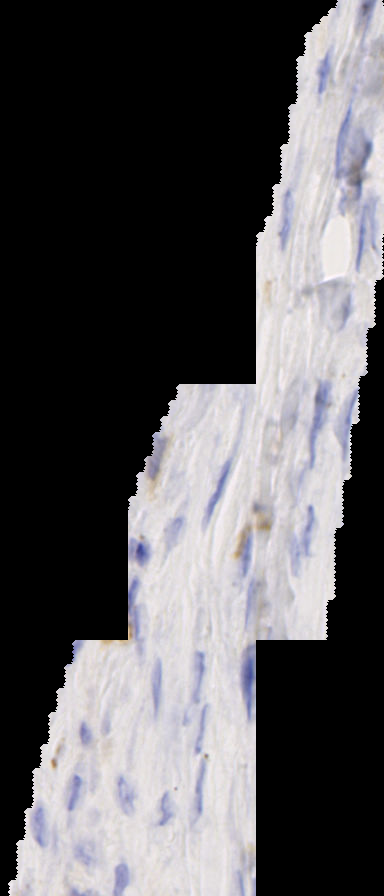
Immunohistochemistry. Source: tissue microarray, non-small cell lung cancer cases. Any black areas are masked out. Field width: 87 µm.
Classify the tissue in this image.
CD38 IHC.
Stroma.